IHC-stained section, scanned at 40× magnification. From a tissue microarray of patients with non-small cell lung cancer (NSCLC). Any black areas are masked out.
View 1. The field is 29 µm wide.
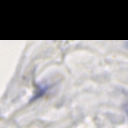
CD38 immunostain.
The region was marked as alveolar tissue.
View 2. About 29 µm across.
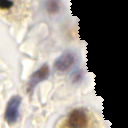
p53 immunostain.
The field consists mainly of alveolar tissue.